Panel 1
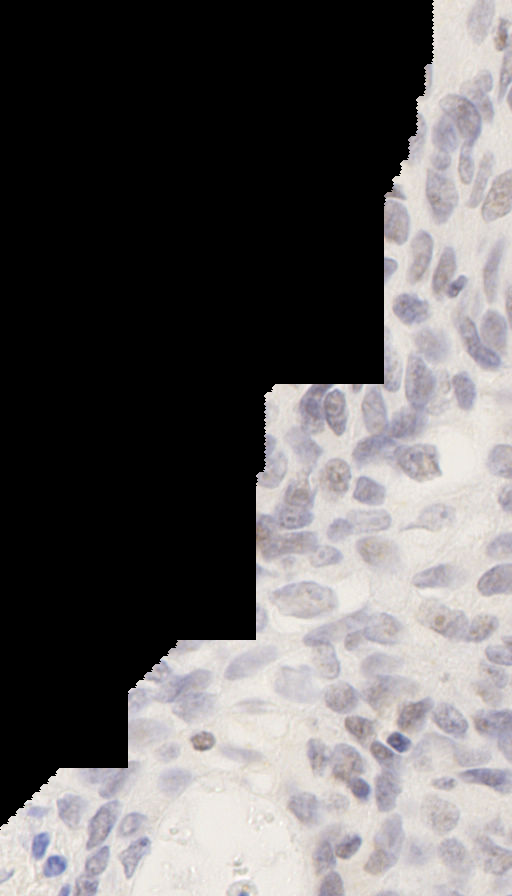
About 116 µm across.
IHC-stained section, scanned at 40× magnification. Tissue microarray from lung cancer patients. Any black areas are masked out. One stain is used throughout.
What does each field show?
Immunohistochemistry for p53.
Tumor tissue.
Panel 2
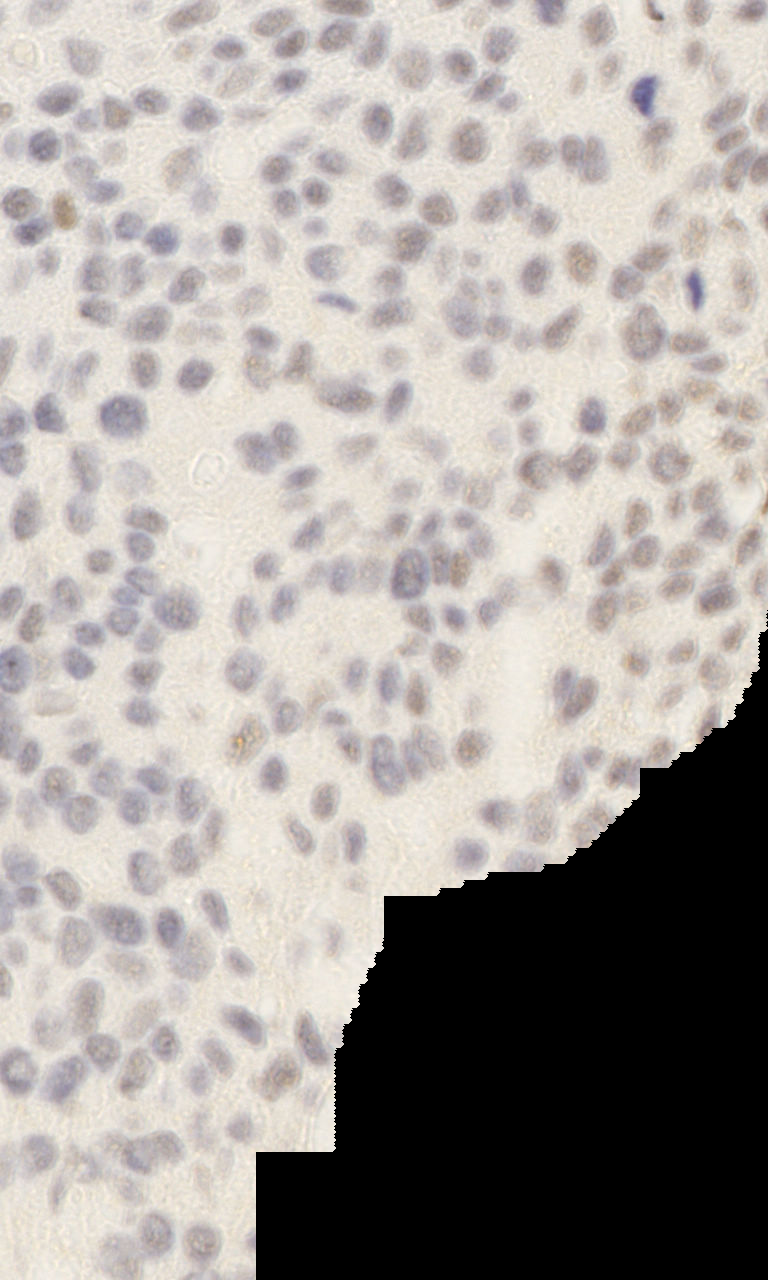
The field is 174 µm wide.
Tumor tissue.
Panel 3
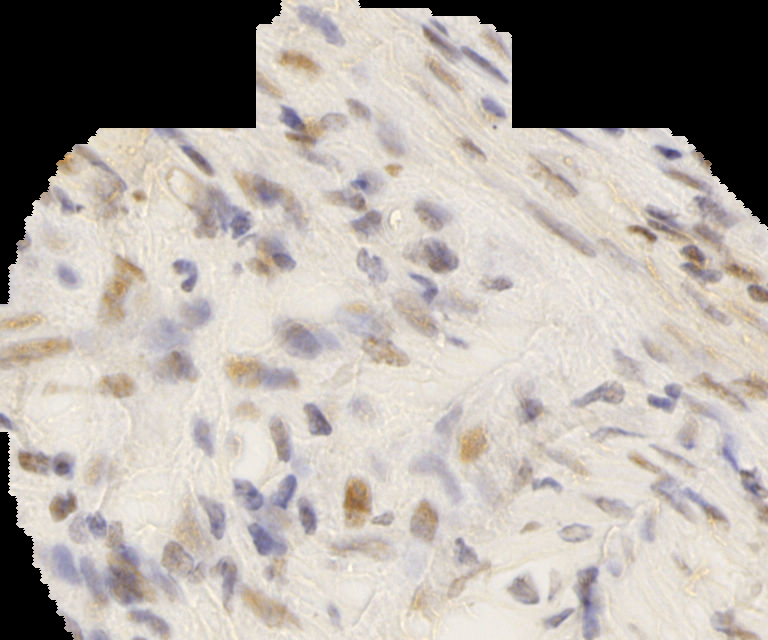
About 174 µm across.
Stromal tissue.
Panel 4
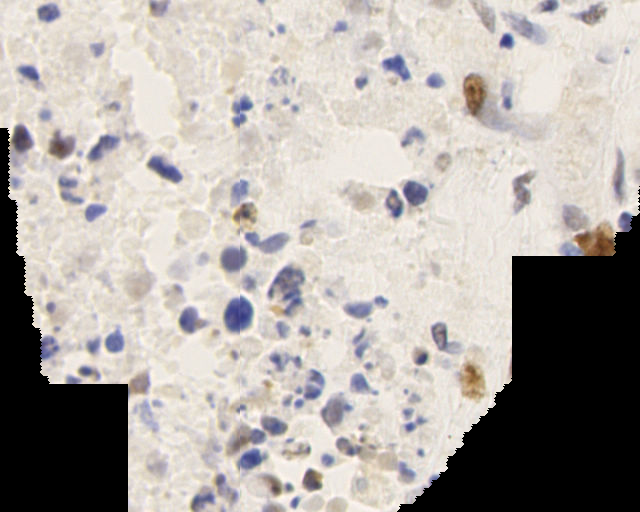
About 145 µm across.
Stromal tissue.